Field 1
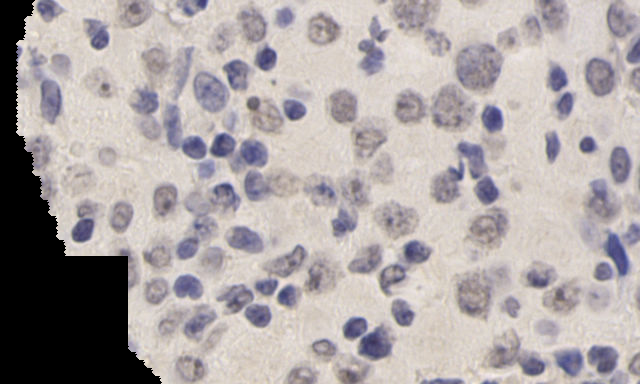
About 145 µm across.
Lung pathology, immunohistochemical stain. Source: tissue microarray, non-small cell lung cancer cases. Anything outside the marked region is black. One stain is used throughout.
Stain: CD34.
The region was marked as tumor cells.
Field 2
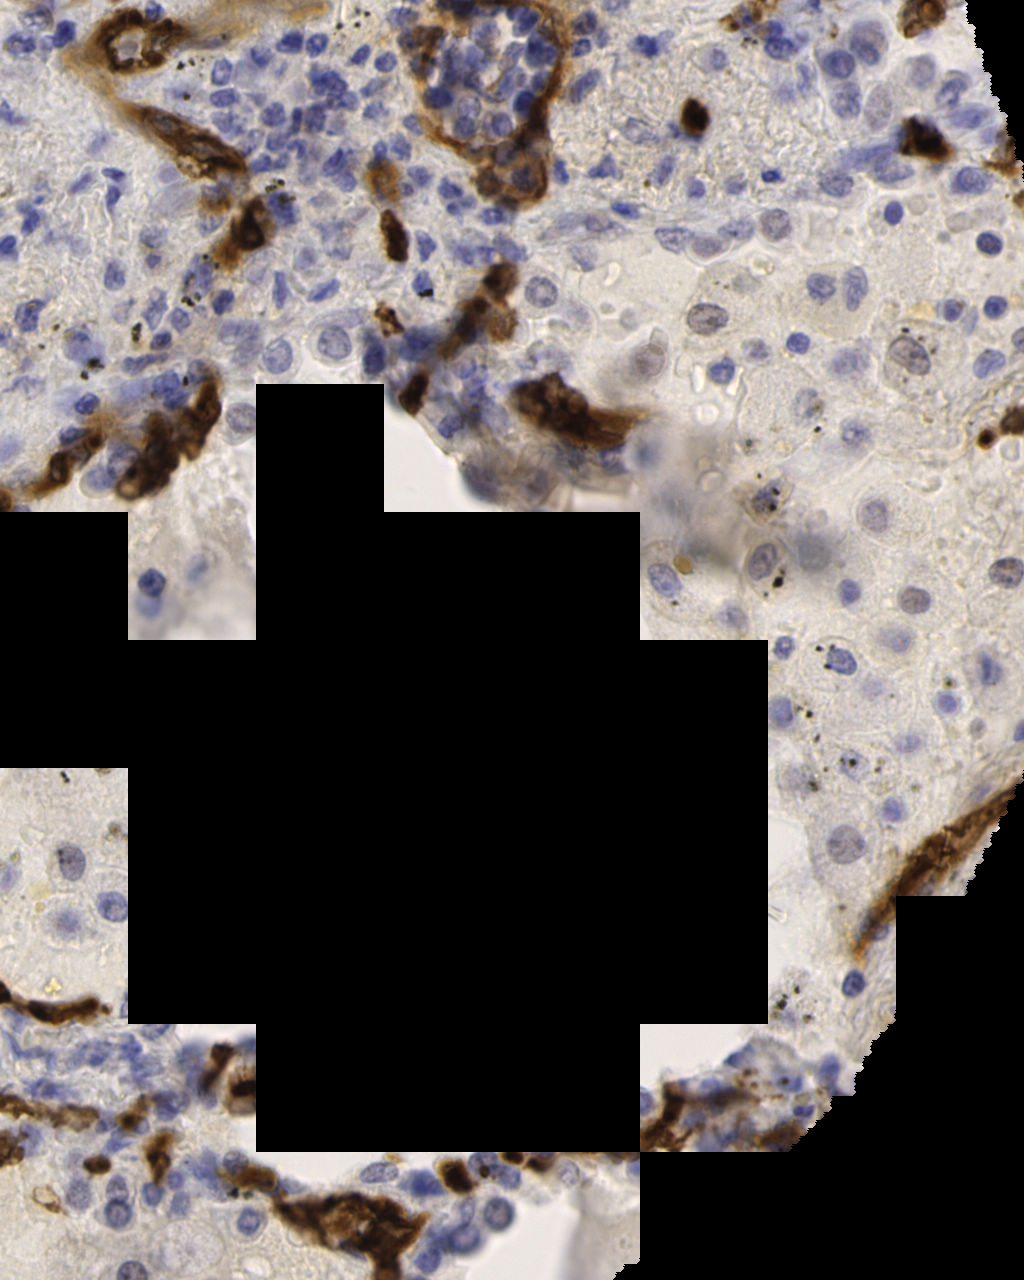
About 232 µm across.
Tissue type: alveolar tissue.